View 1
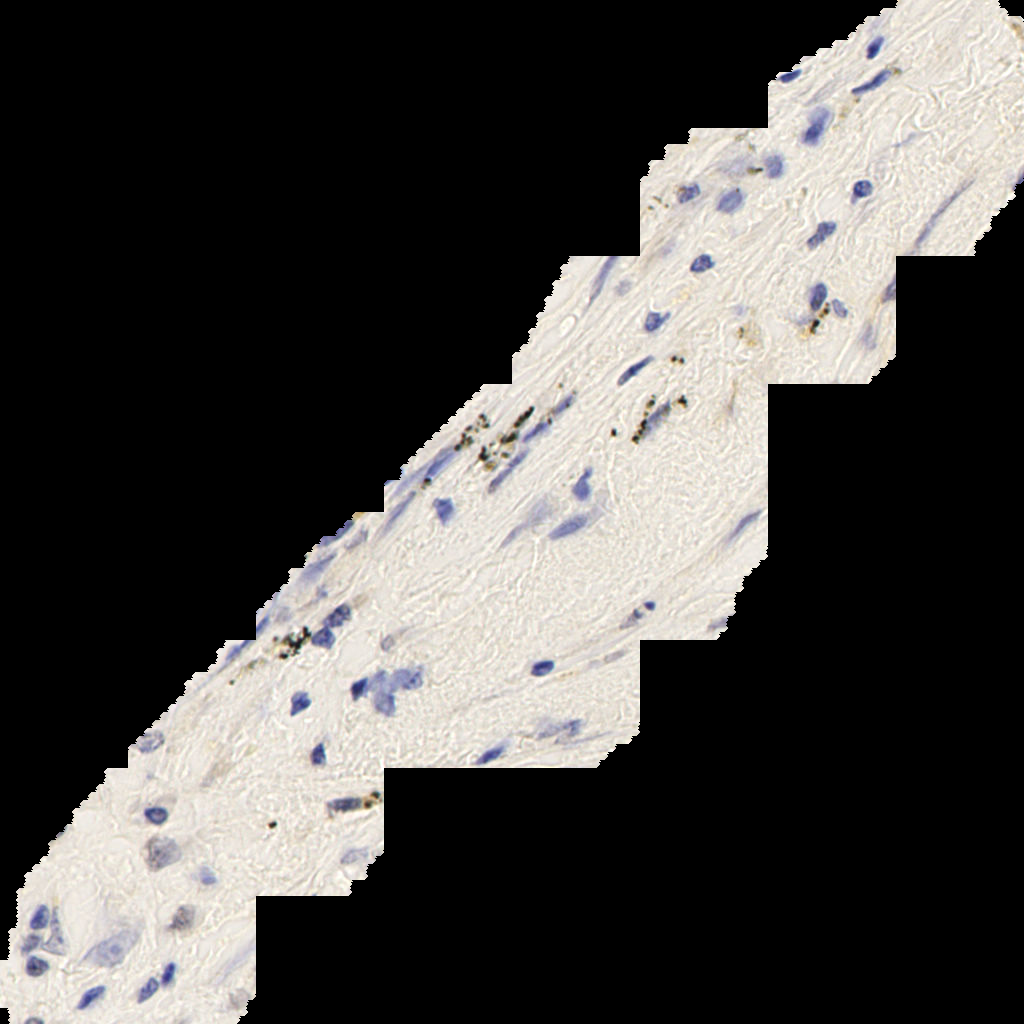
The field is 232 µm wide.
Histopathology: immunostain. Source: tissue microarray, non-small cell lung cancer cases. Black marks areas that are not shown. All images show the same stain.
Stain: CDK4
Tissue: stroma
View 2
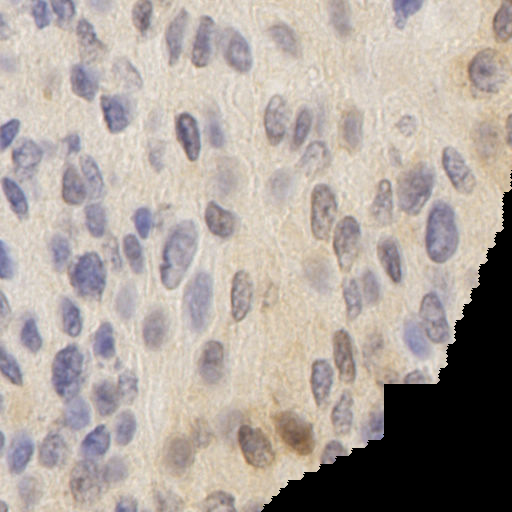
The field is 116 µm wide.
Tissue: tumor
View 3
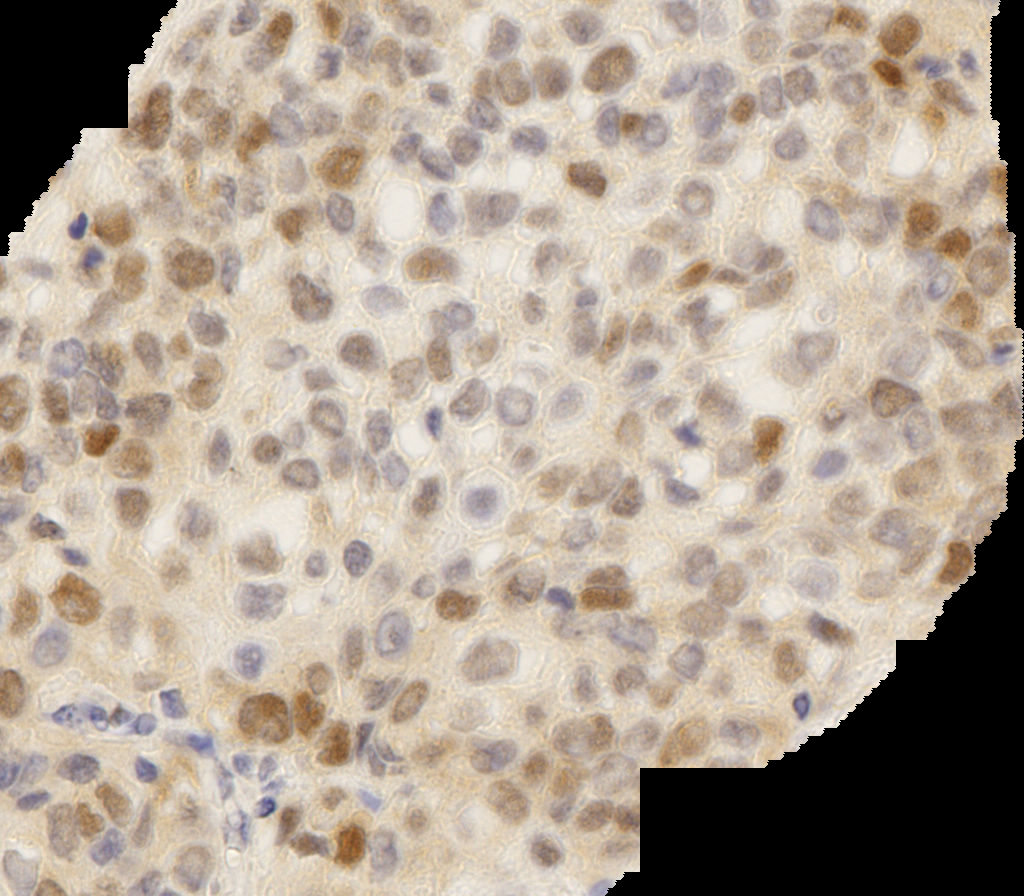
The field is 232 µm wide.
Tissue: tumor
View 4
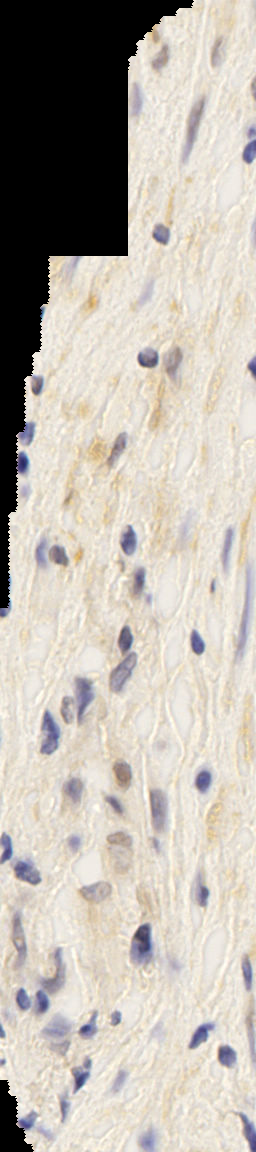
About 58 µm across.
Tissue: stroma